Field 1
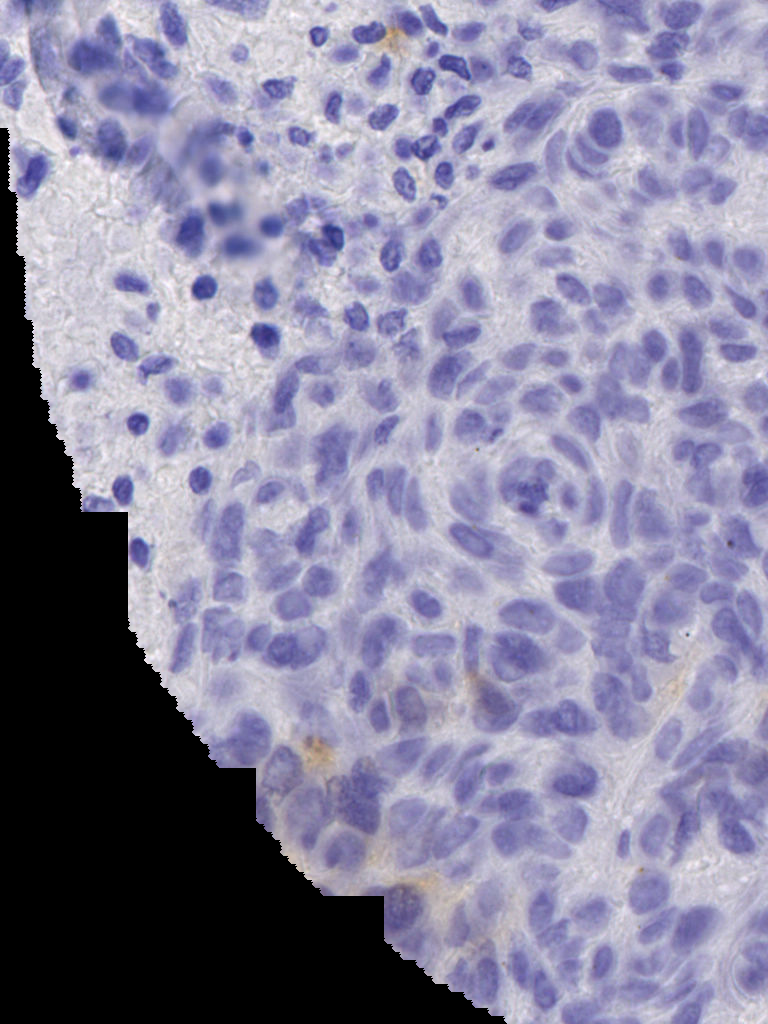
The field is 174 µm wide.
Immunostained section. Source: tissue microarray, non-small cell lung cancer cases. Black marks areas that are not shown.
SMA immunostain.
Tissue type: tumor cells.
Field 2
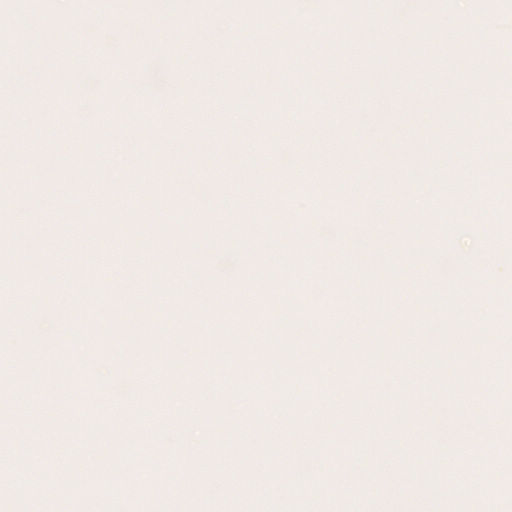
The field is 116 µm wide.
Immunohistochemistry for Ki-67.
Tissue type: background.
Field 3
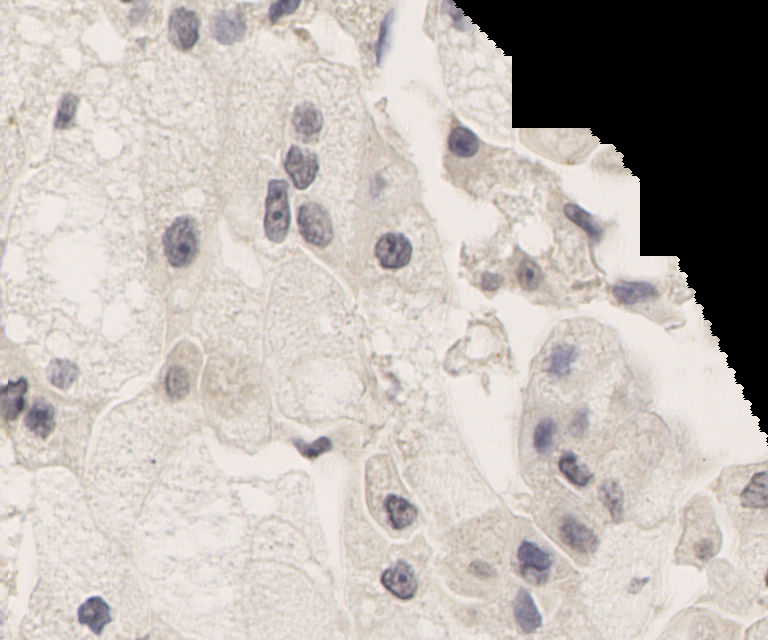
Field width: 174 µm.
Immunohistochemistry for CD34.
The region was marked as tumor cells.